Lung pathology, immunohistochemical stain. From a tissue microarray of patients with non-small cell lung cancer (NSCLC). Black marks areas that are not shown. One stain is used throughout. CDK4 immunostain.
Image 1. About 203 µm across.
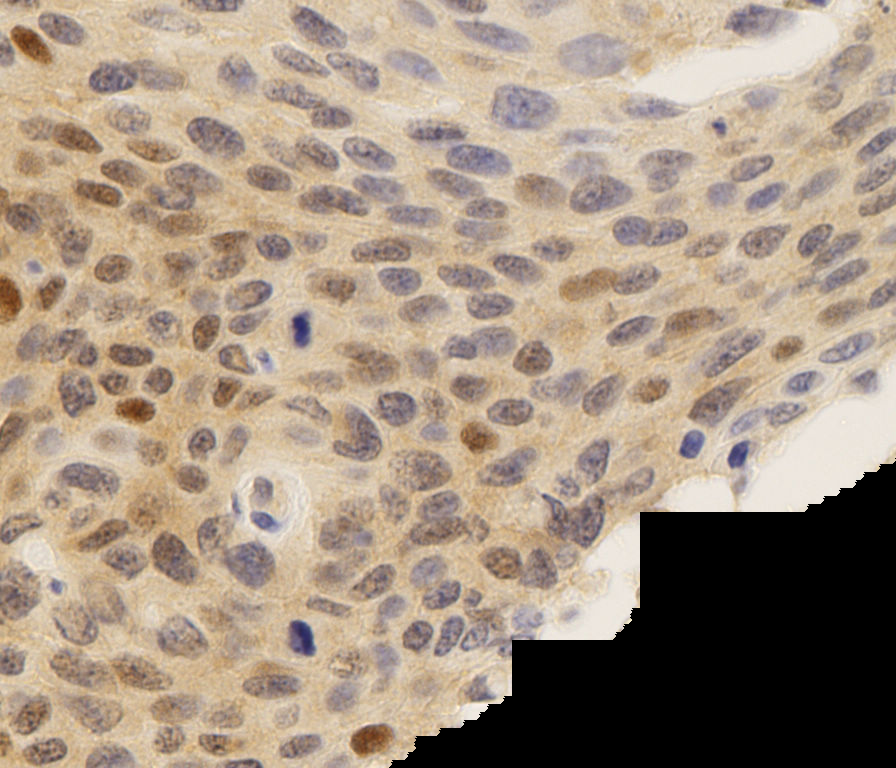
Tumor cells.
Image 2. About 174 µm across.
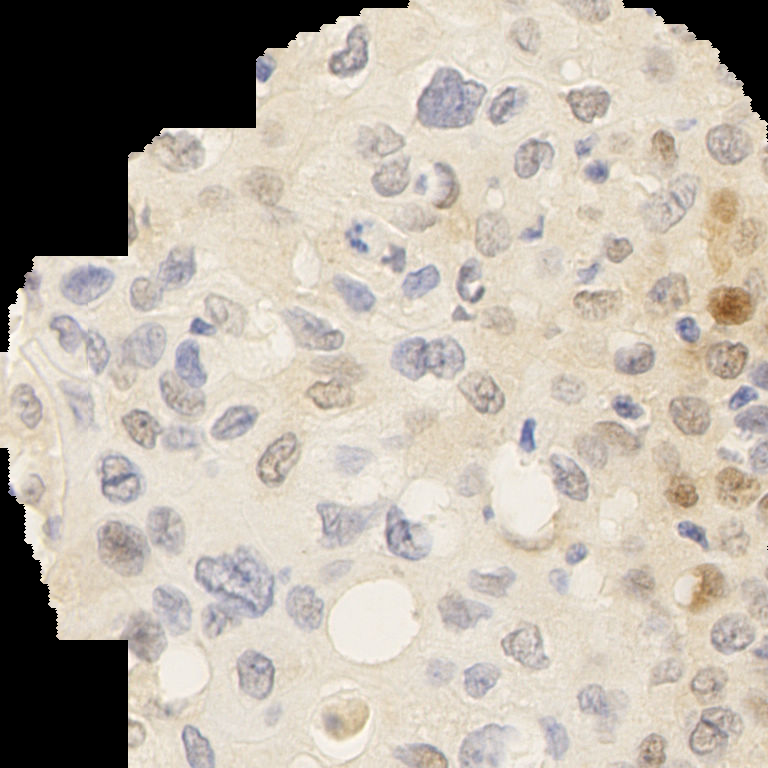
Predominantly tumor cells.
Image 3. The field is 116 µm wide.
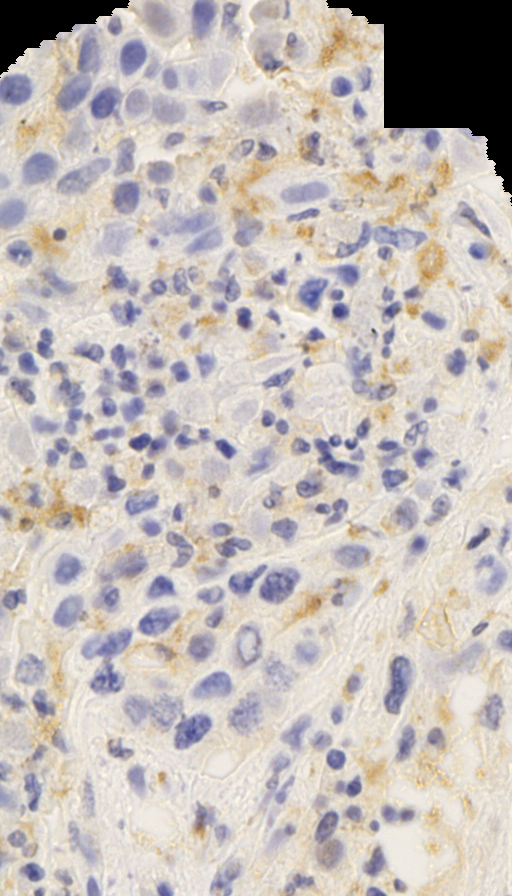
The field consists mainly of stromal tissue.
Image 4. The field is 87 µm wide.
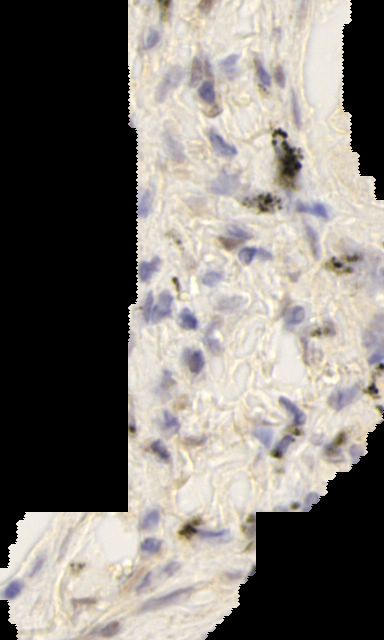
Predominantly stromal tissue.